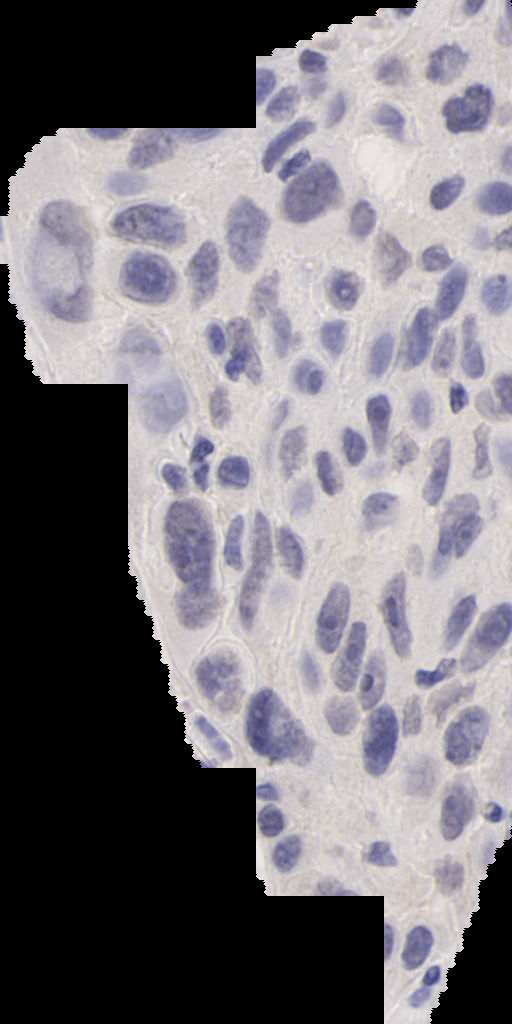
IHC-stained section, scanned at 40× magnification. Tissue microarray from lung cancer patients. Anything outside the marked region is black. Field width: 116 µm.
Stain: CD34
Tissue: tumor